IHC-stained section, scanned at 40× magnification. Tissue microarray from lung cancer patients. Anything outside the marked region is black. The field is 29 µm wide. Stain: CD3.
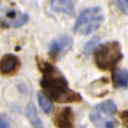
Tissue: alveoli